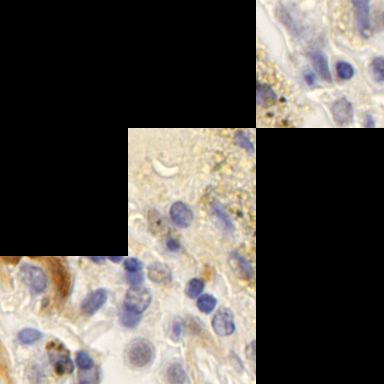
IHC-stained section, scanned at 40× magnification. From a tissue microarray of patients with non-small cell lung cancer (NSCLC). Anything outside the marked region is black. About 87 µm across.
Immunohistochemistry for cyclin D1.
The field consists mainly of alveoli.